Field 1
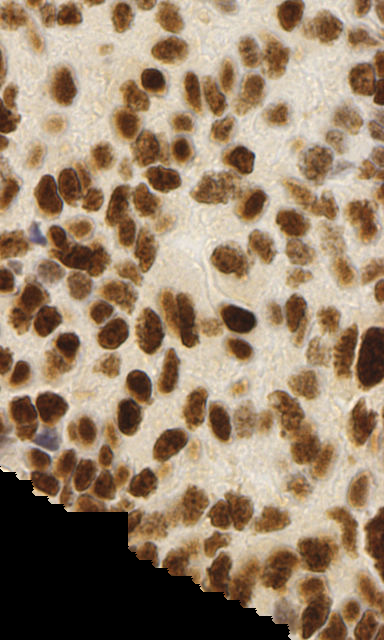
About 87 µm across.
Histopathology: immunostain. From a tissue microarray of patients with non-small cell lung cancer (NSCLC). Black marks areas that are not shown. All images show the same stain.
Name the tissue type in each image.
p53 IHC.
Tumor.
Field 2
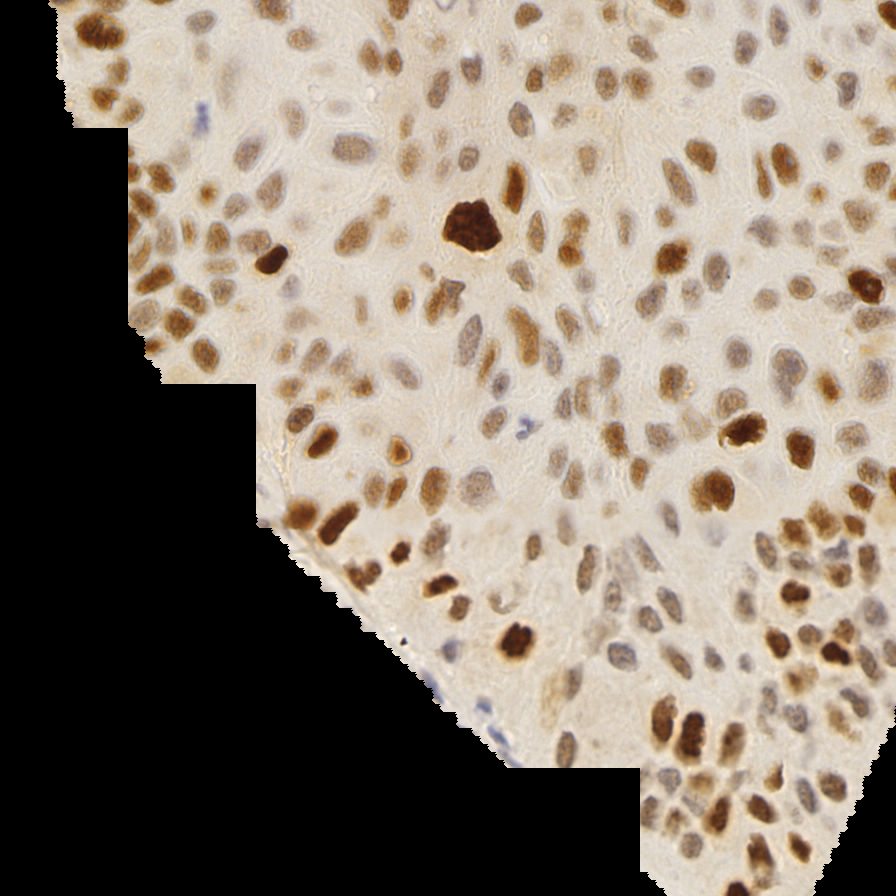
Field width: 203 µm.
Tumor.